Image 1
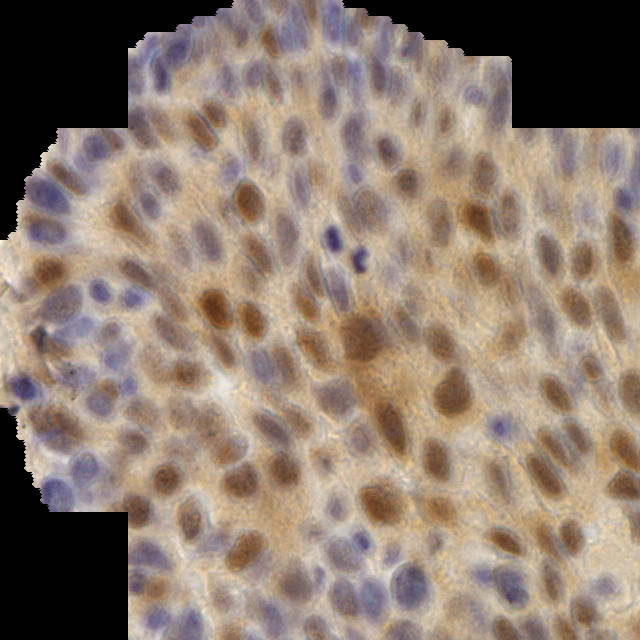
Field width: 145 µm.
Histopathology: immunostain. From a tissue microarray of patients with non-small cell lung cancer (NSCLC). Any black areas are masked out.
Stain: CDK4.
This field shows tumor cells.
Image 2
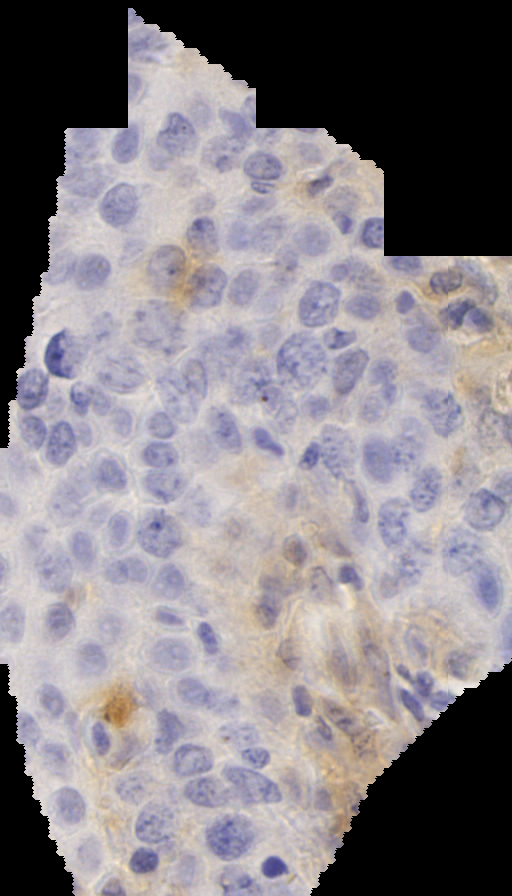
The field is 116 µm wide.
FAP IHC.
Tumor cells.
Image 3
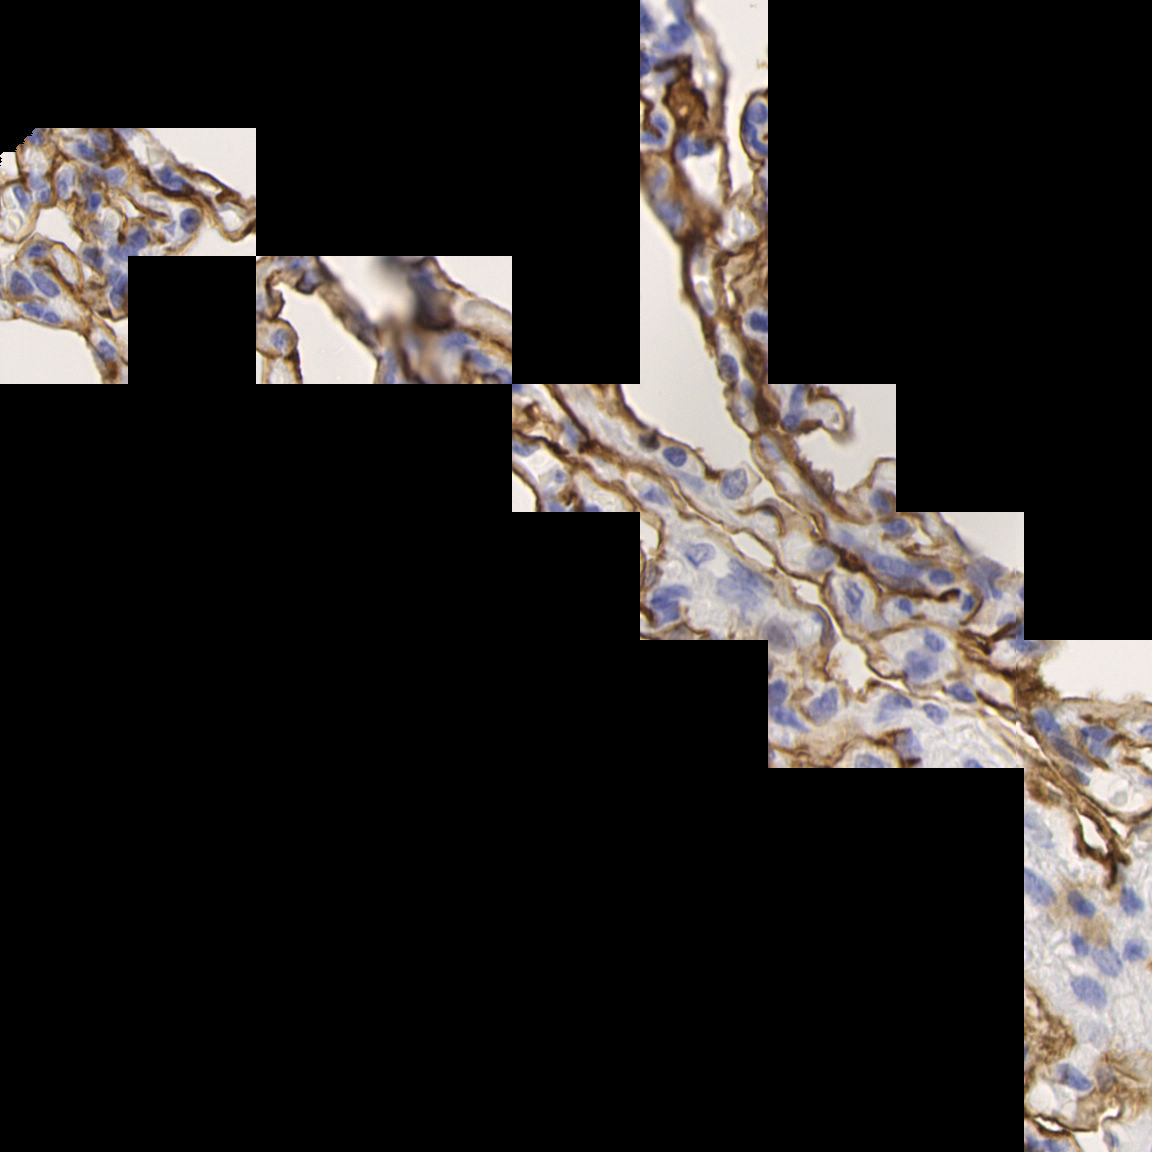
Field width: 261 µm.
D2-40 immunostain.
Predominantly alveoli.